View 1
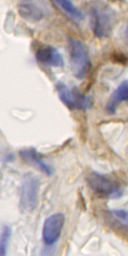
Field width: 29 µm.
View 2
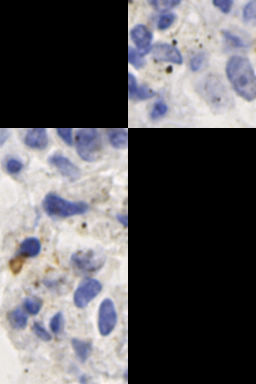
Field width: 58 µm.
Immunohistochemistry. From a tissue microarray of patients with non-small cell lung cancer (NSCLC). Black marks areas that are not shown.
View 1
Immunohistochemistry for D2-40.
Tissue type: alveolar tissue.
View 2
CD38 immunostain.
The region was marked as alveolar tissue.